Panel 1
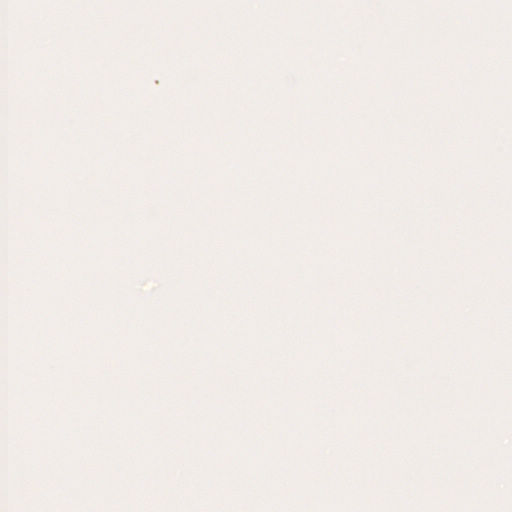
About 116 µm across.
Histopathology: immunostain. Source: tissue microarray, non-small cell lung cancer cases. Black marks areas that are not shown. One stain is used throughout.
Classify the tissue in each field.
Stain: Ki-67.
Background.
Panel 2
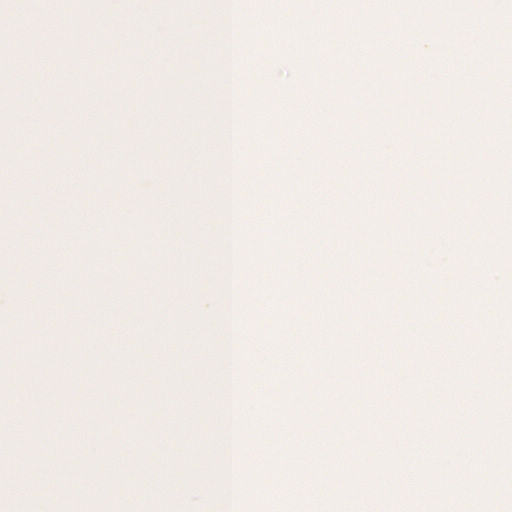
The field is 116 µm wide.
Background.